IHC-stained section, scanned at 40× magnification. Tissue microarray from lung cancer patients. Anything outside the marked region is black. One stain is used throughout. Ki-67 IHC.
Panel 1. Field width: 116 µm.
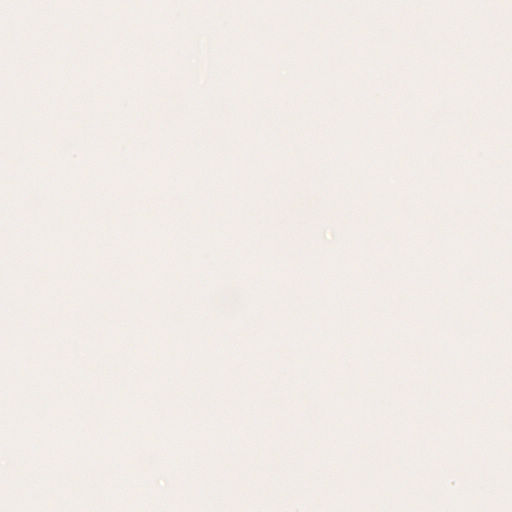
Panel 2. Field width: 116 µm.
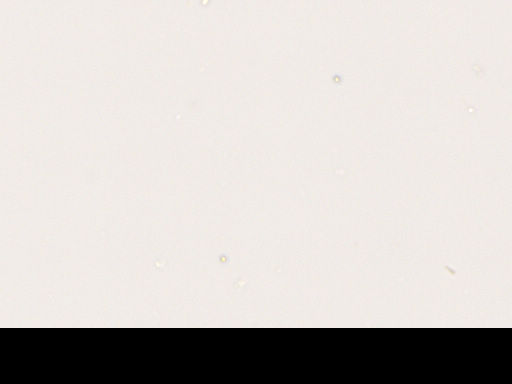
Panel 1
Background.
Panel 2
Tissue type: background.